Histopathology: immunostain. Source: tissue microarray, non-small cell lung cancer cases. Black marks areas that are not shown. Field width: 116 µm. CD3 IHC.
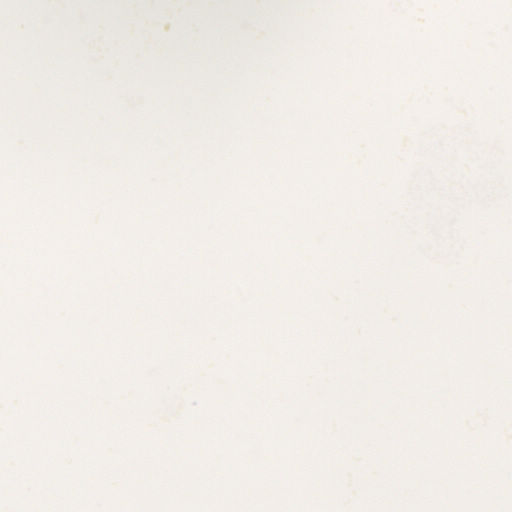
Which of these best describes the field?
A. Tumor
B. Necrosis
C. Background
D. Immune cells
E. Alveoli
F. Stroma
C. Background